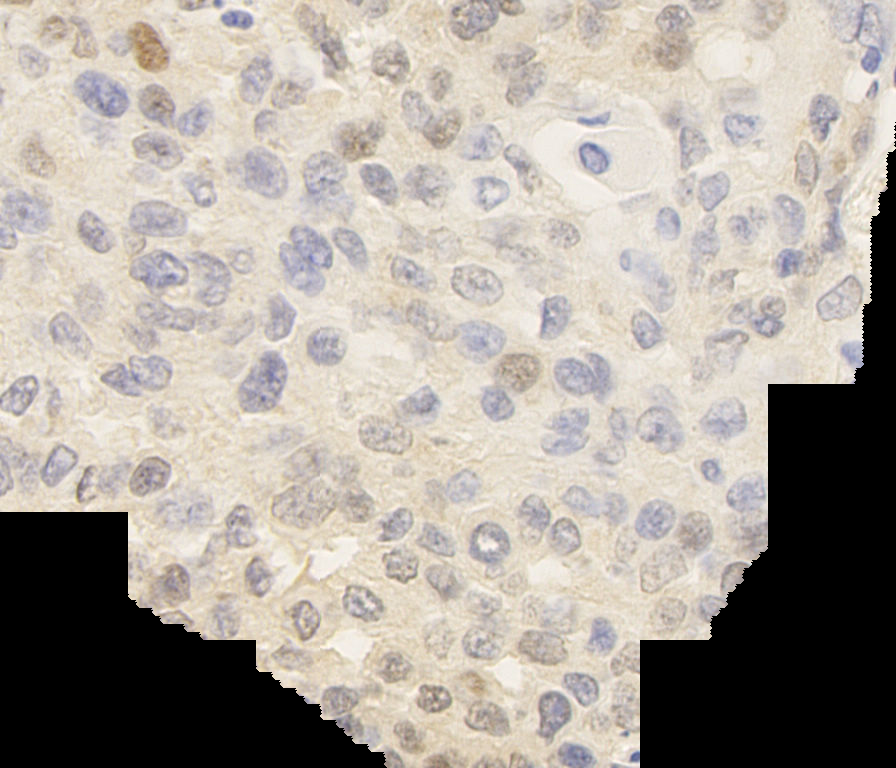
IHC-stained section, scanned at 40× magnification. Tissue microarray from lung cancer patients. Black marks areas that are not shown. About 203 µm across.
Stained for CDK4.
The field consists mainly of tumor tissue.